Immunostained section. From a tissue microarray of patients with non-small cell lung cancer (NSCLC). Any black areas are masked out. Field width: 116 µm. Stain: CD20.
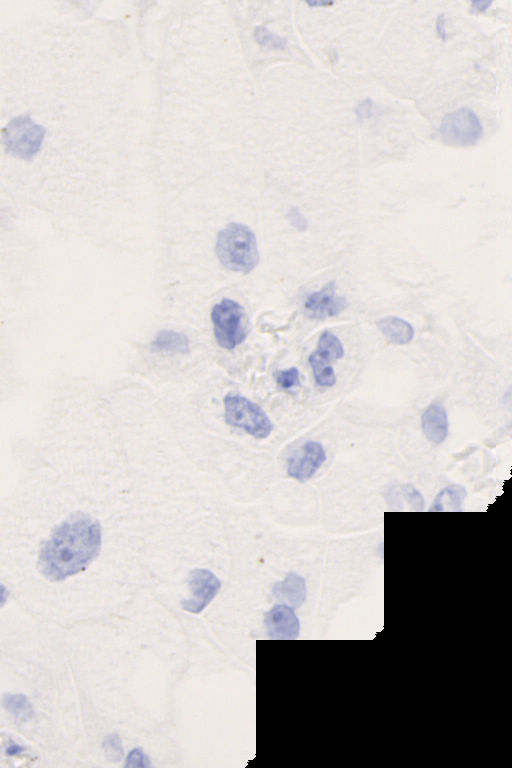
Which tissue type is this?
Tumor.